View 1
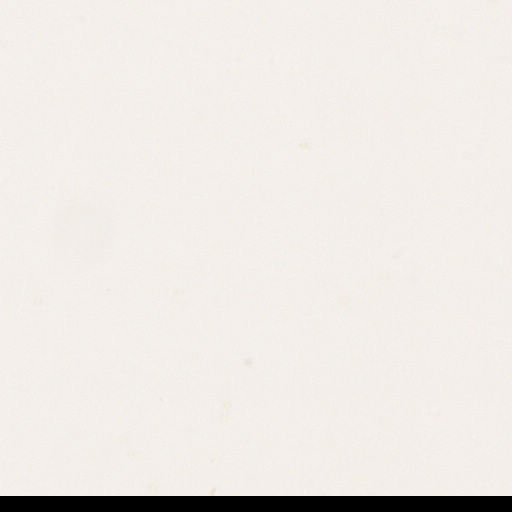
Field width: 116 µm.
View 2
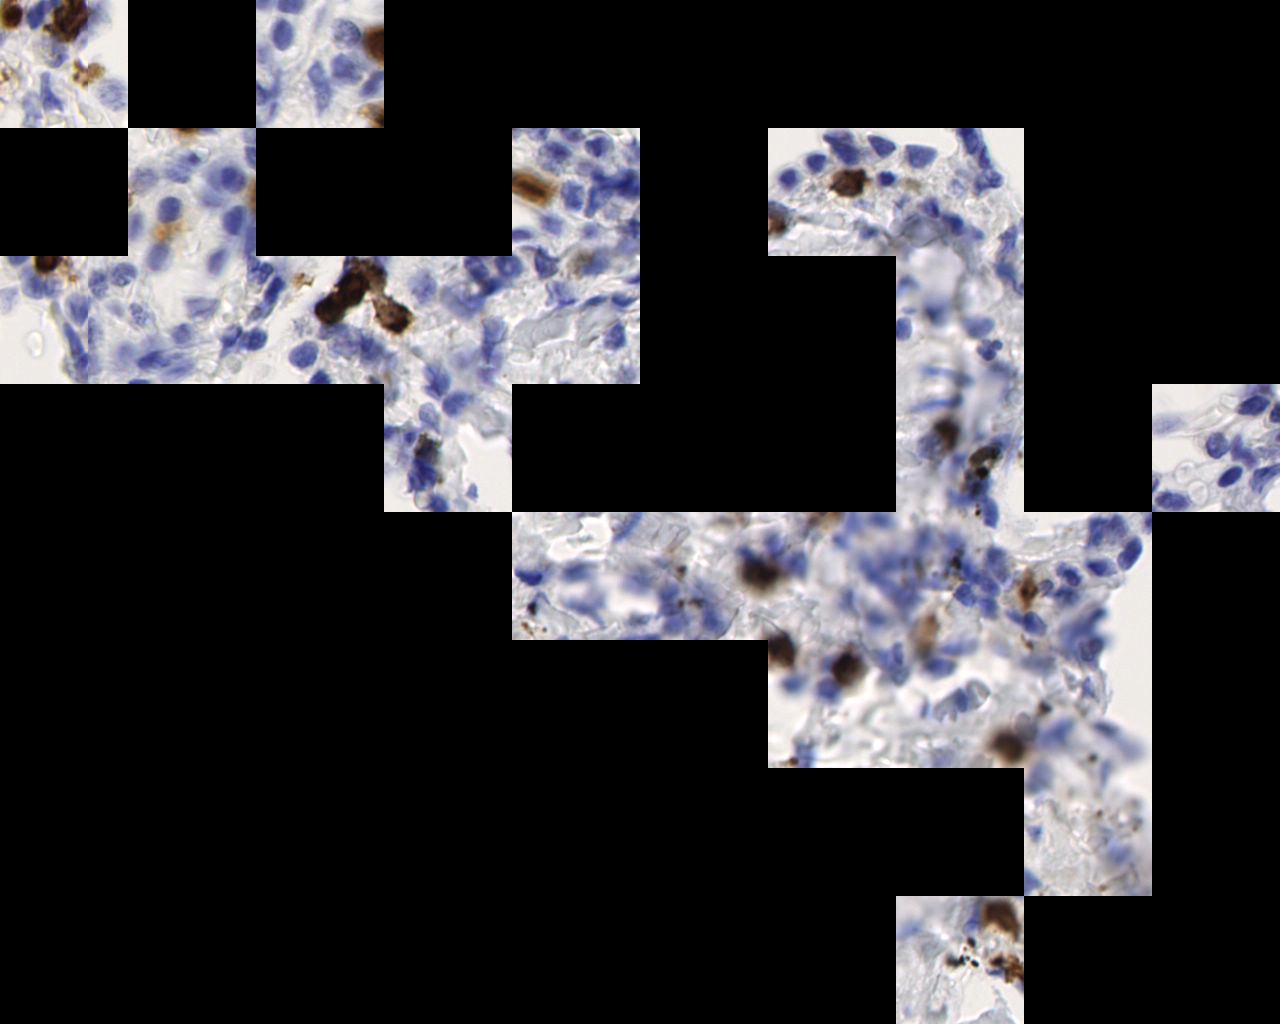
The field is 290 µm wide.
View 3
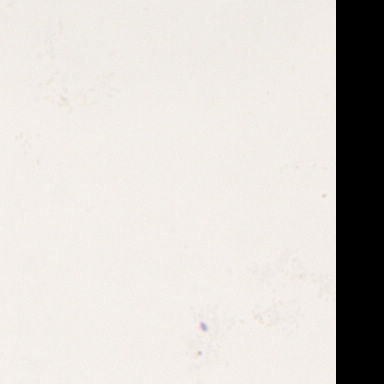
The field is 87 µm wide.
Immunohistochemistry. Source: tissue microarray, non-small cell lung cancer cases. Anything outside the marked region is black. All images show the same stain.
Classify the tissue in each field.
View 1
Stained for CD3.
Background.
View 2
Alveoli.
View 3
Background.